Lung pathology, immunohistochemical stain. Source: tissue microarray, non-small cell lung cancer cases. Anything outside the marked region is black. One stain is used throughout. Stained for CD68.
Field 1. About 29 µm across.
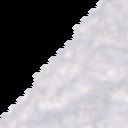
{"tissue": "necrosis"}
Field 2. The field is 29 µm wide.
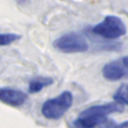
{"tissue": "alveoli"}